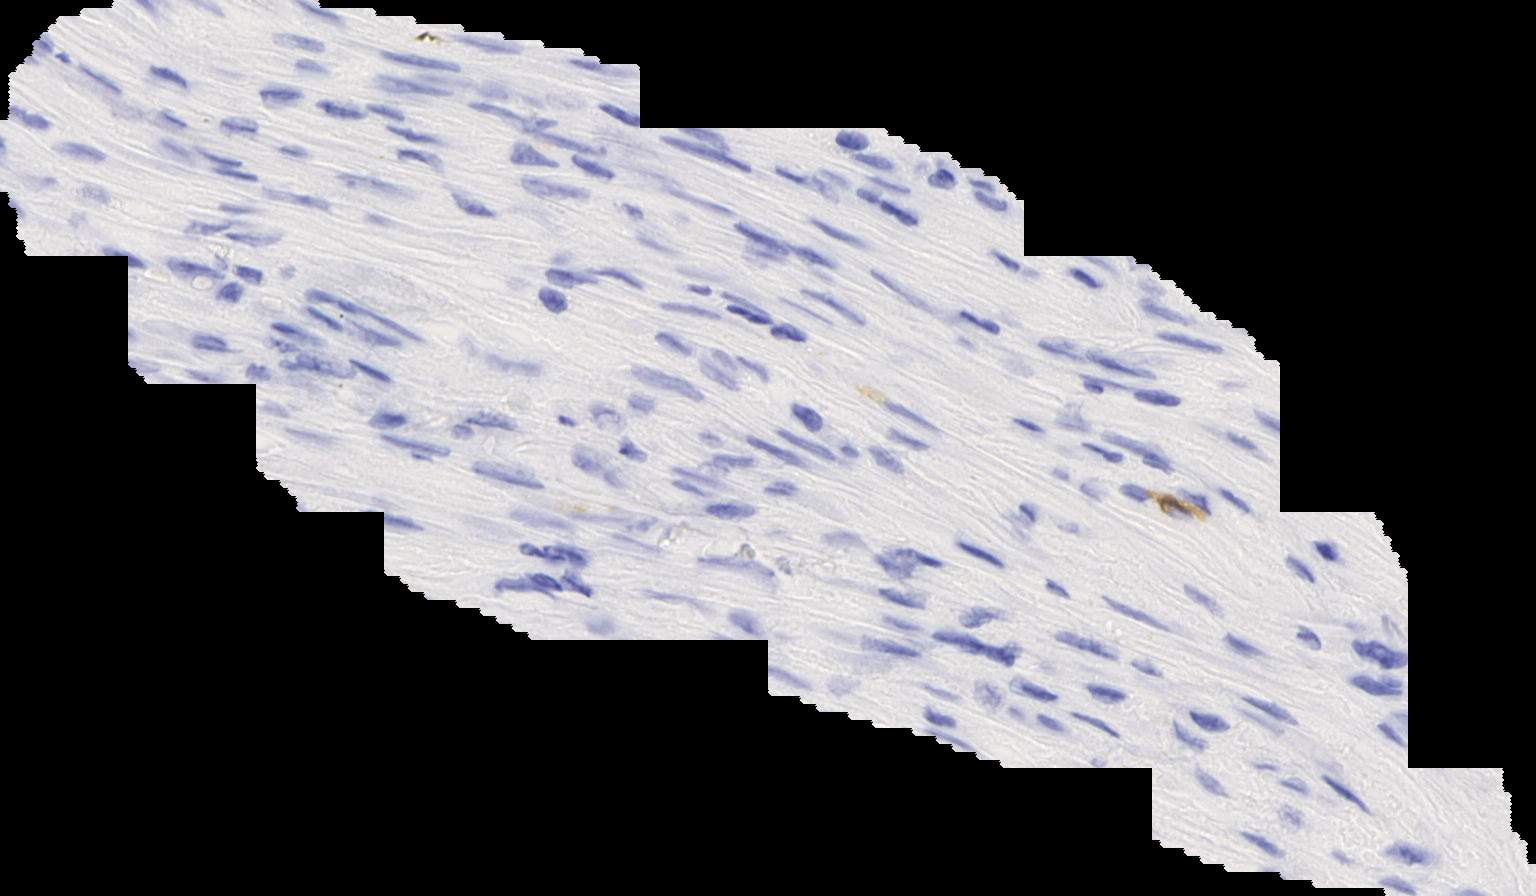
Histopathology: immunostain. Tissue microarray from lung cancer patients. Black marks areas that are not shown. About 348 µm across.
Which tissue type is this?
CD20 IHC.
Stroma.